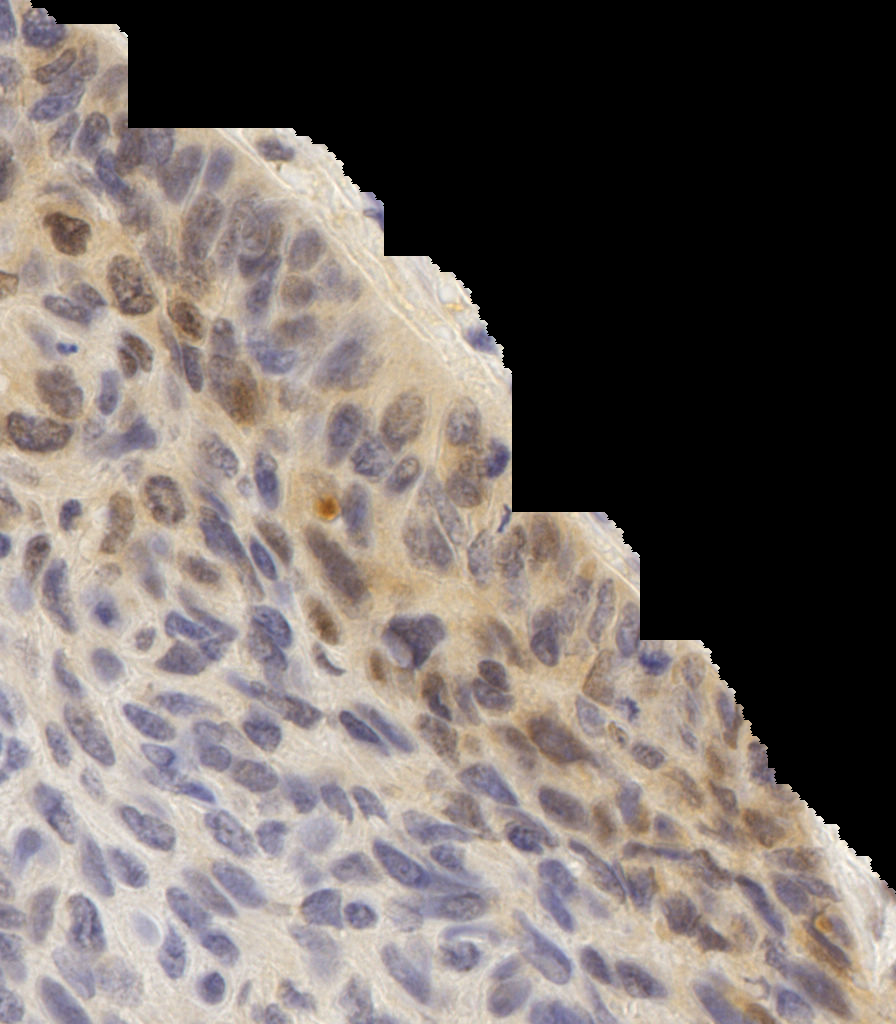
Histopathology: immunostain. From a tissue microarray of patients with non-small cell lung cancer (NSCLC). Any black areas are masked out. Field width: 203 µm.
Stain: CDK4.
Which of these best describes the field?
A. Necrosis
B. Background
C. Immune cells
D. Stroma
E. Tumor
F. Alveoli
E. Tumor